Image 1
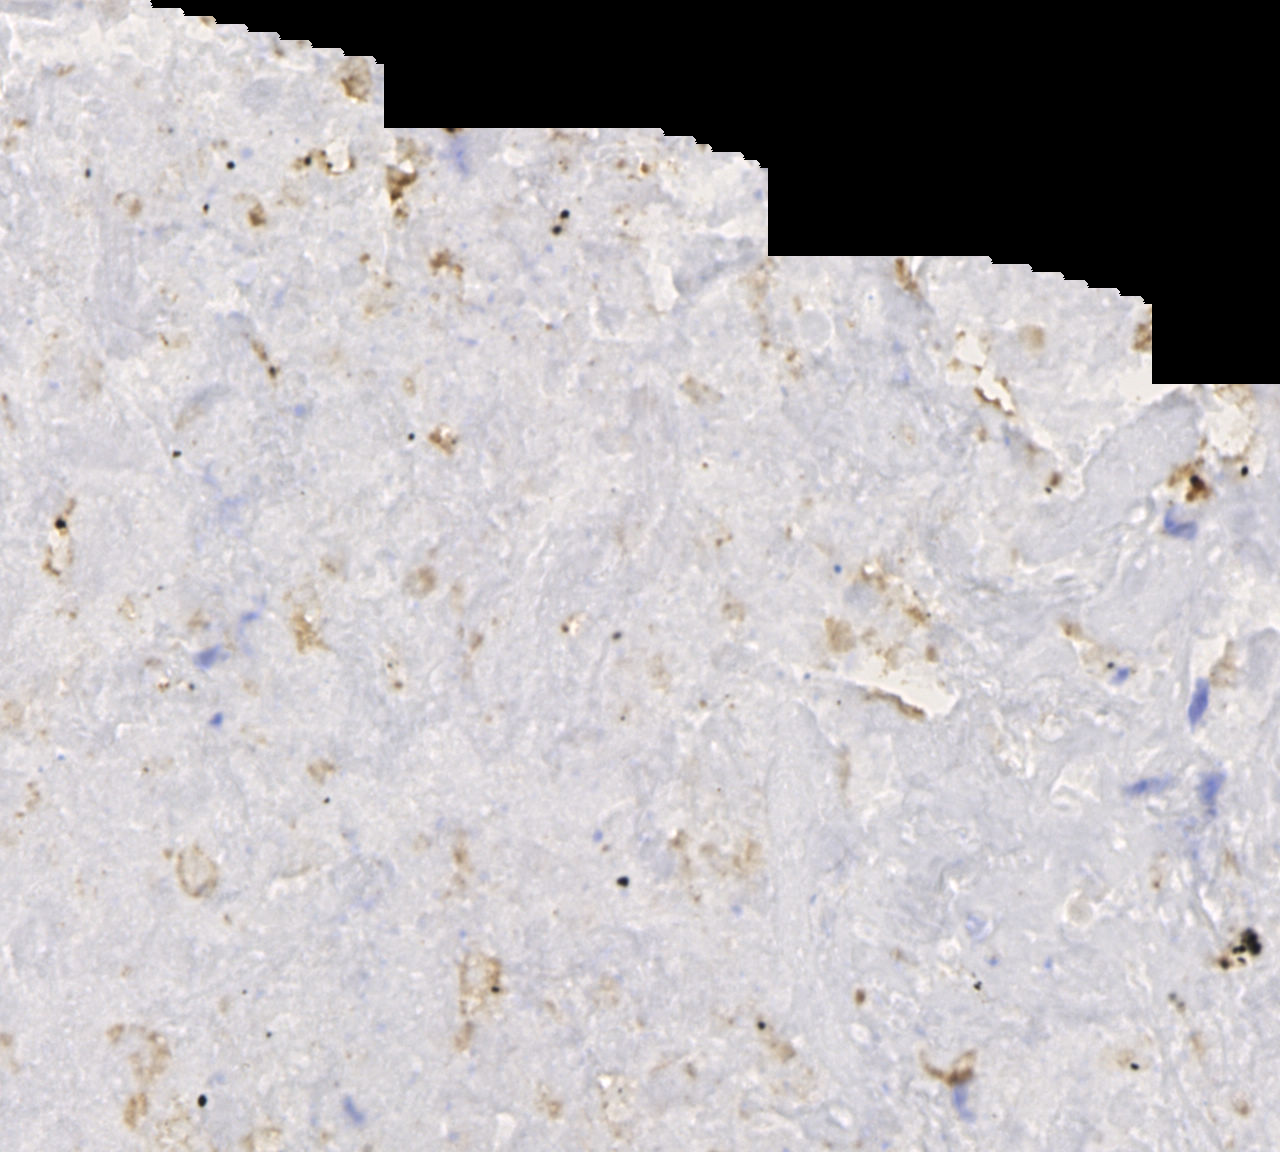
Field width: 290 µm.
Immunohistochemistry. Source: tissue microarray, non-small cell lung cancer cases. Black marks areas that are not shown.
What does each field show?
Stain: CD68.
Necrotic tissue.
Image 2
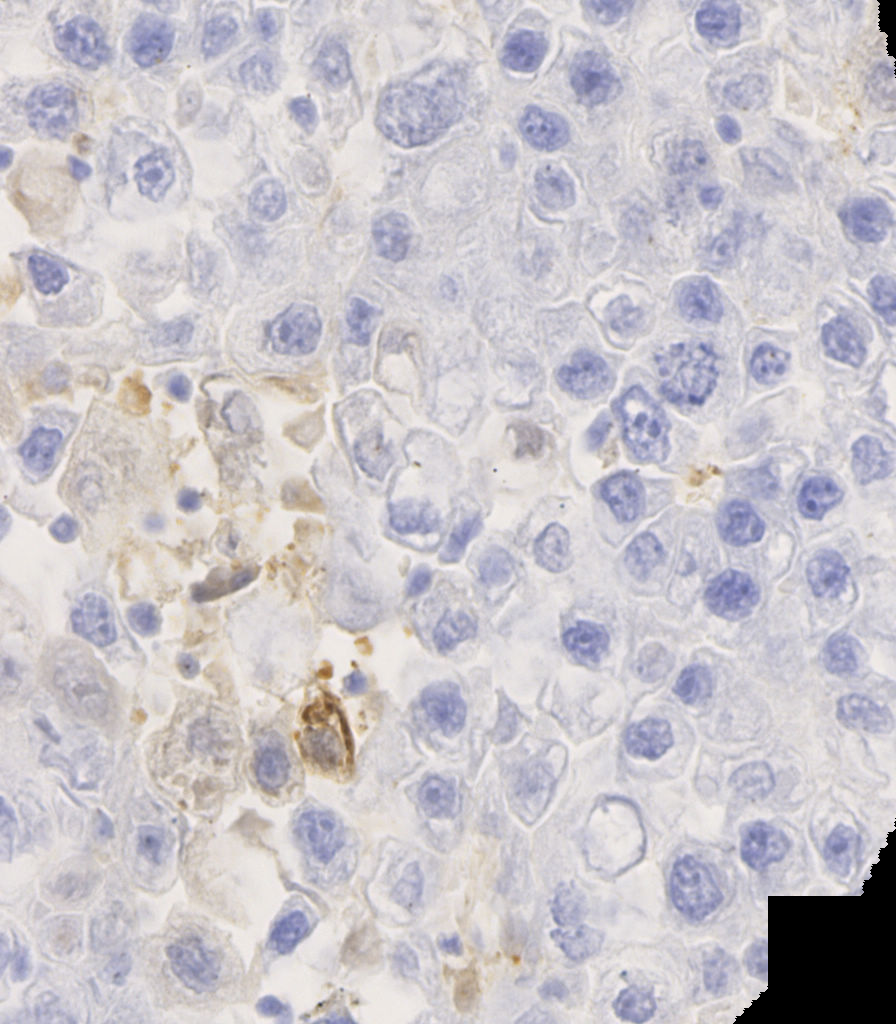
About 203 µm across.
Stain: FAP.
Tumor.
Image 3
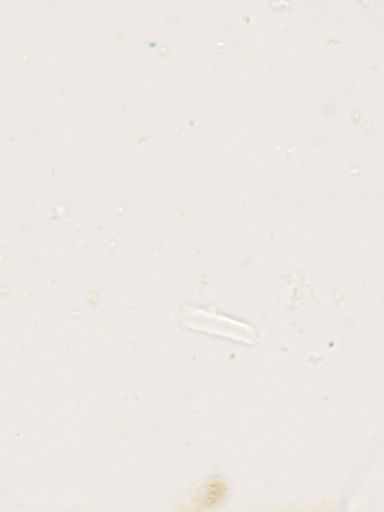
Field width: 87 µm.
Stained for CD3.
Background.